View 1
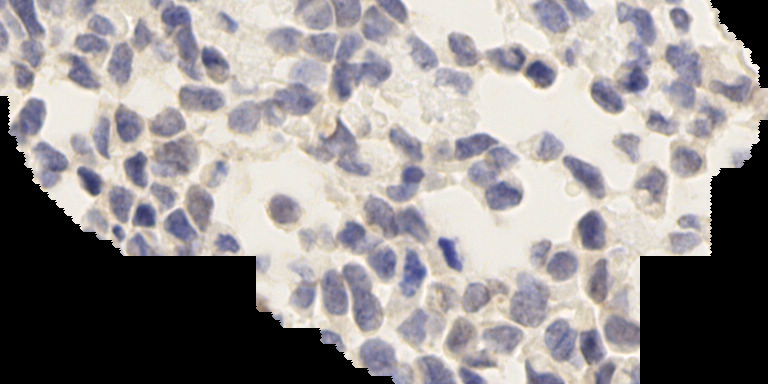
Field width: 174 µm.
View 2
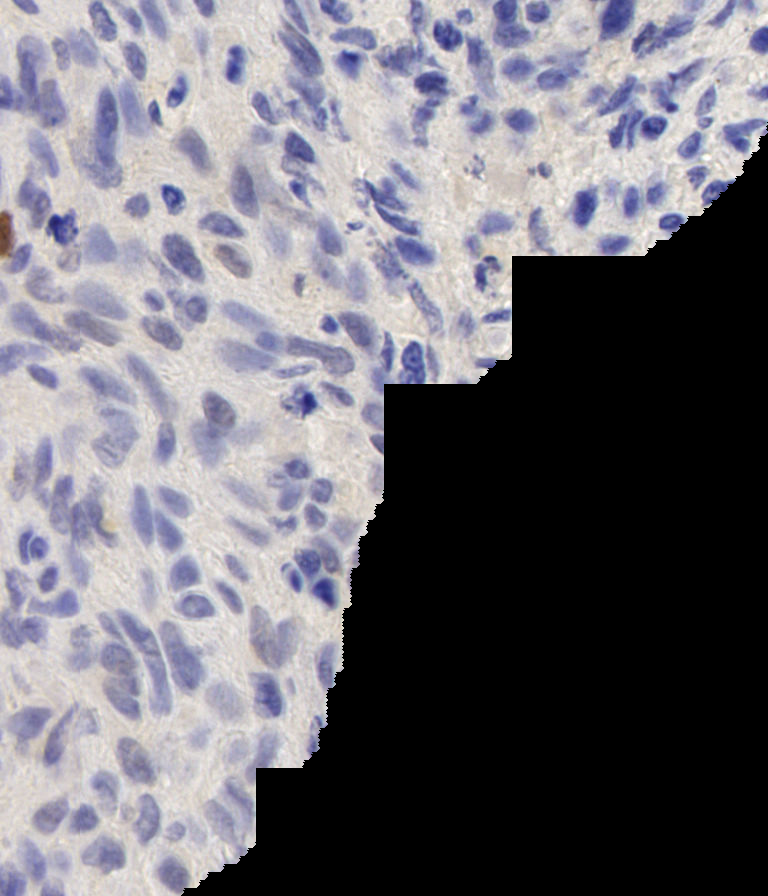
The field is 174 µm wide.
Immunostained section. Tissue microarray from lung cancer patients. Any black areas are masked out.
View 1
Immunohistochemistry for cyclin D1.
Tumor cells.
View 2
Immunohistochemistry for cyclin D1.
This field shows tumor cells.